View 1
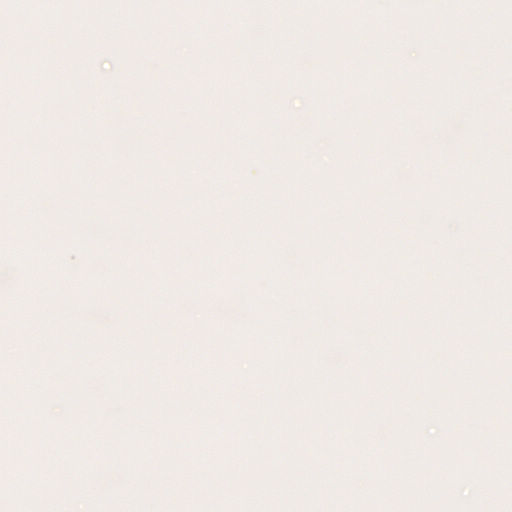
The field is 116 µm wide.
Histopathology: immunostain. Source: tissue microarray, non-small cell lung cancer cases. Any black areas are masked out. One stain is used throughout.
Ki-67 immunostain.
Labeled "background".
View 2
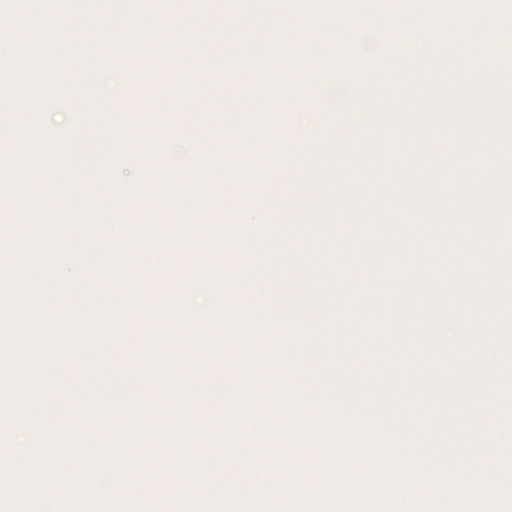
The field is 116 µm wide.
Tissue type: background.
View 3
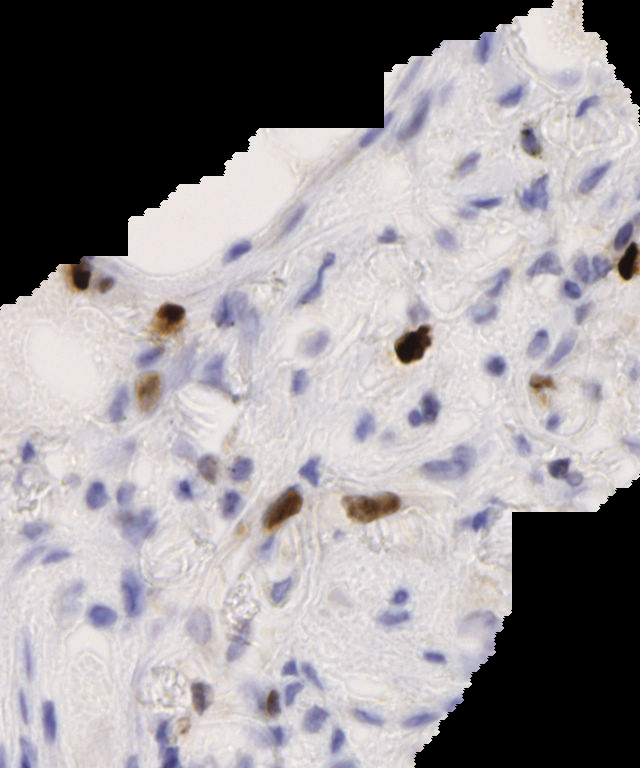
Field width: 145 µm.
Tissue type: stroma.
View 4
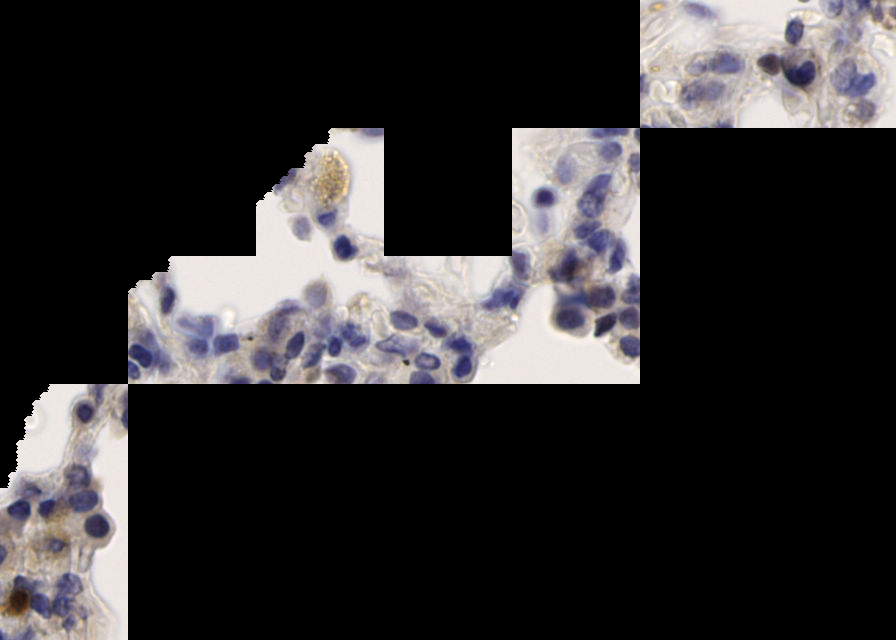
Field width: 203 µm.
This field shows alveoli.